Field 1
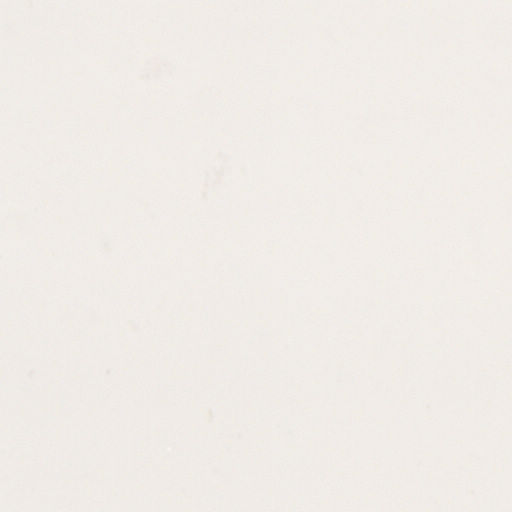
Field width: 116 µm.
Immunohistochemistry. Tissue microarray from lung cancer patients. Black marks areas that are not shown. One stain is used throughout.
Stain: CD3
Tissue: background
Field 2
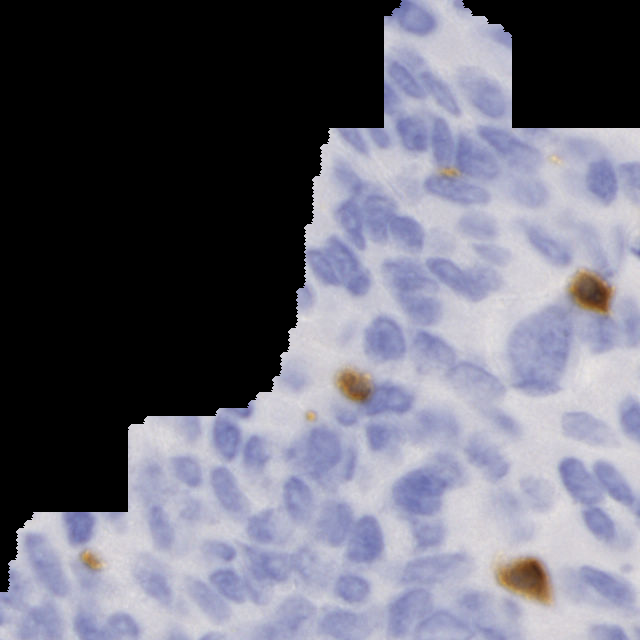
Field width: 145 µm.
Tissue: tumor
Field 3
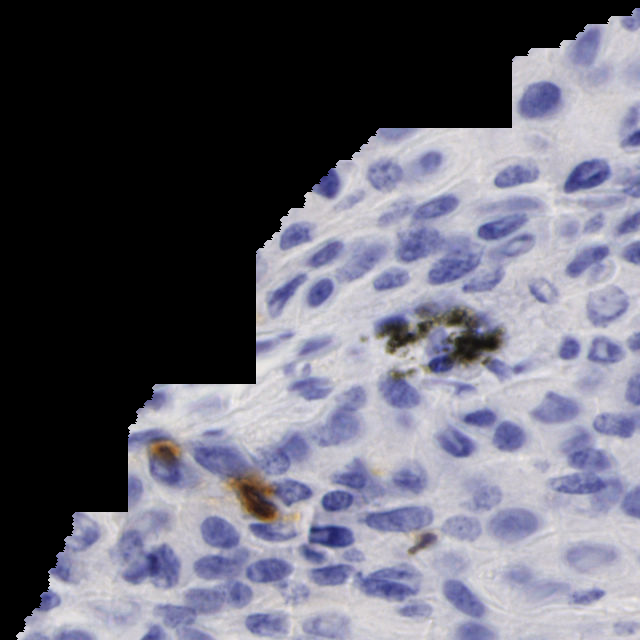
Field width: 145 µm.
Tissue: tumor
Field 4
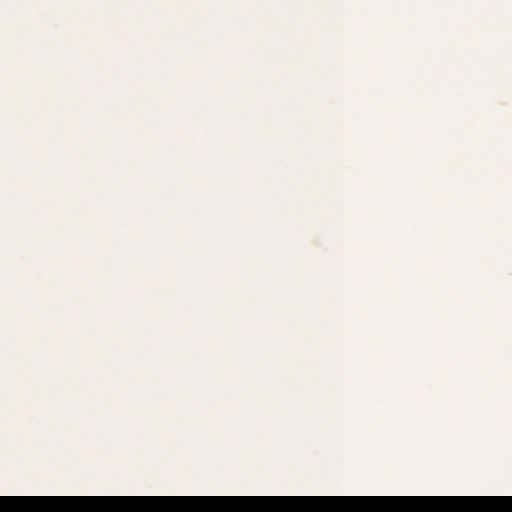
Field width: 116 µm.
Tissue: background